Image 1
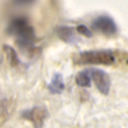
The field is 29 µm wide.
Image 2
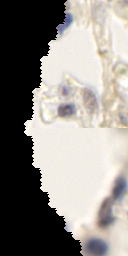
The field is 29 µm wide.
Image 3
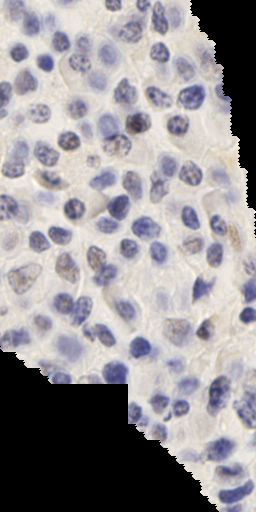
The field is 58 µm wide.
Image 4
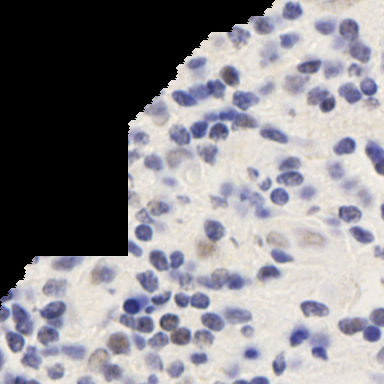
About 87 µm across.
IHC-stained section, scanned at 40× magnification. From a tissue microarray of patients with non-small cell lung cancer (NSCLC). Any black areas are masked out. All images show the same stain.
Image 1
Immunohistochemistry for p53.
Tissue type: alveoli.
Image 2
Alveoli.
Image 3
Tissue type: immune cells.
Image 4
Predominantly immune cells.